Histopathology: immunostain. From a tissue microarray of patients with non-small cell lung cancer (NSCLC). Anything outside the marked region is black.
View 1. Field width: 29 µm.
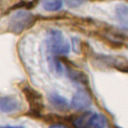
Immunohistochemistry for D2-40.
The region was marked as alveoli.
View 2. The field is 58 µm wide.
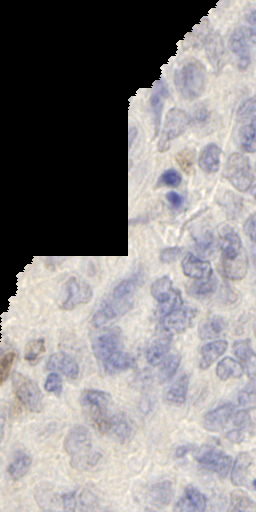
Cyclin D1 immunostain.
Tumor cells.
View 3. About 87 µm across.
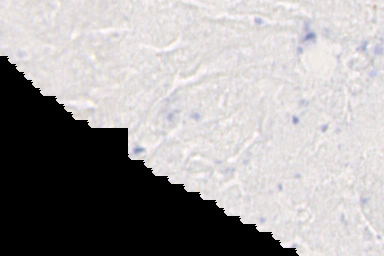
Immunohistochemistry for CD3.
Tissue type: necrosis.